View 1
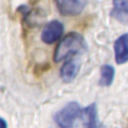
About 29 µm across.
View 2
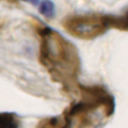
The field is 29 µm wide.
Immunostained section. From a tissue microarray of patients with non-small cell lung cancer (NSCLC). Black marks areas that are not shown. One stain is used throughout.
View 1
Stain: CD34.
The field consists mainly of alveoli.
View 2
Alveoli.